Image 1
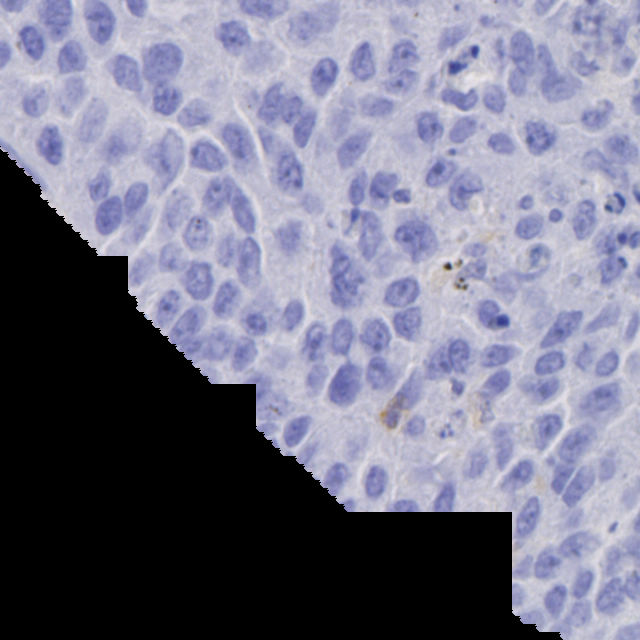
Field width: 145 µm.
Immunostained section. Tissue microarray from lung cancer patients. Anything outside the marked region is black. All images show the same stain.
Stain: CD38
Tissue: tumor
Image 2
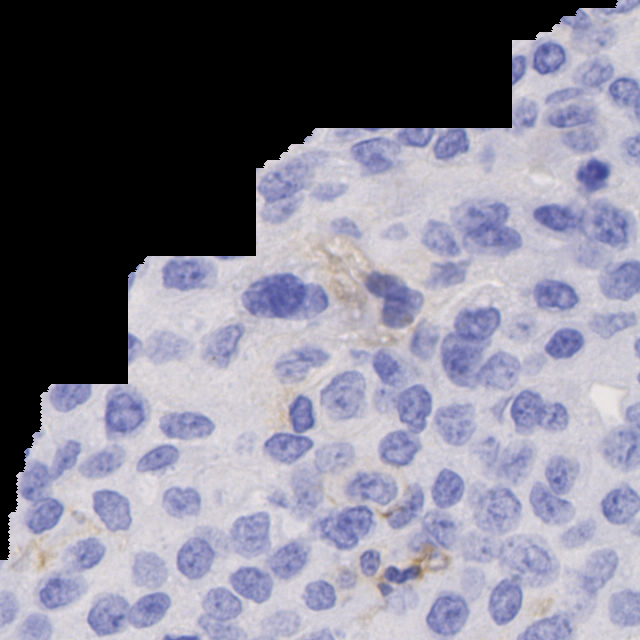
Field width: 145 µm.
Tissue: tumor
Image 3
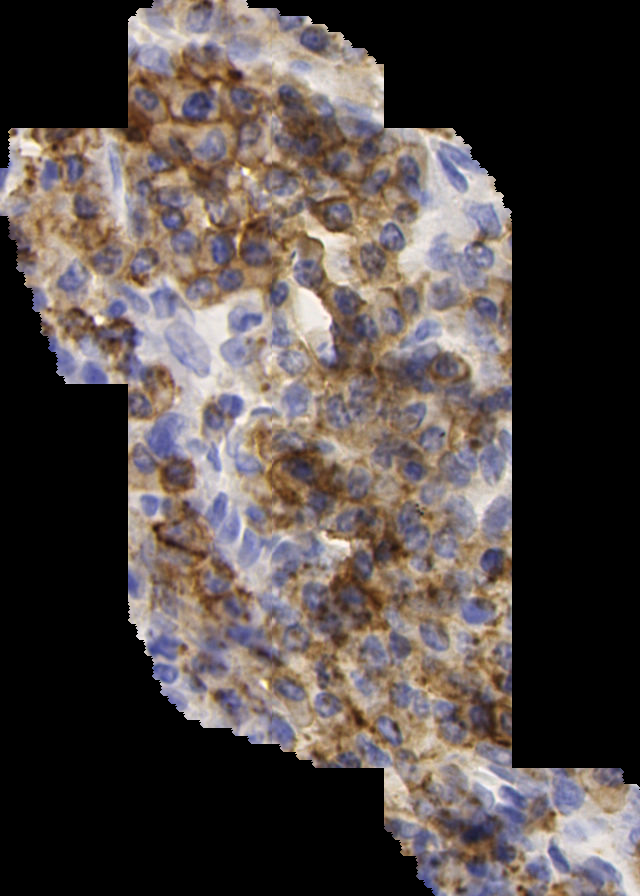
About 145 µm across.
Tissue: immune cells
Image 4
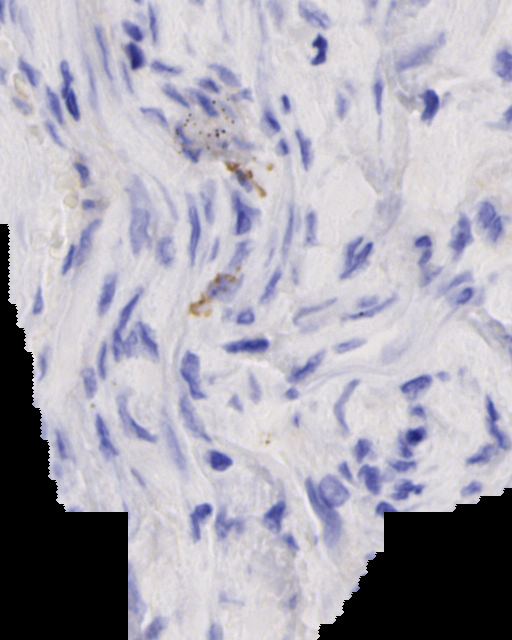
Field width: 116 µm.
Tissue: stroma